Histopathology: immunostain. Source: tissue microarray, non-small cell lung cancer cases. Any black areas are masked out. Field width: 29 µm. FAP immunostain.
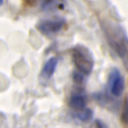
The region was marked as alveolar tissue.